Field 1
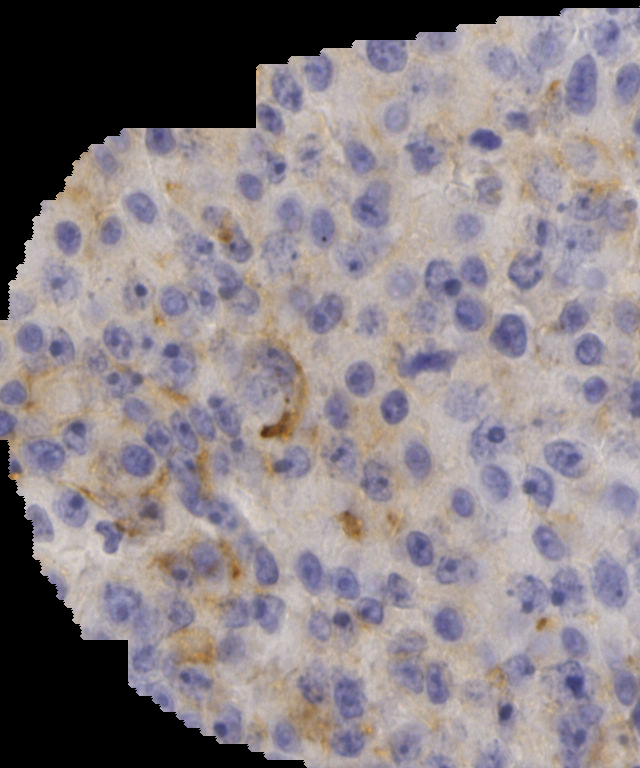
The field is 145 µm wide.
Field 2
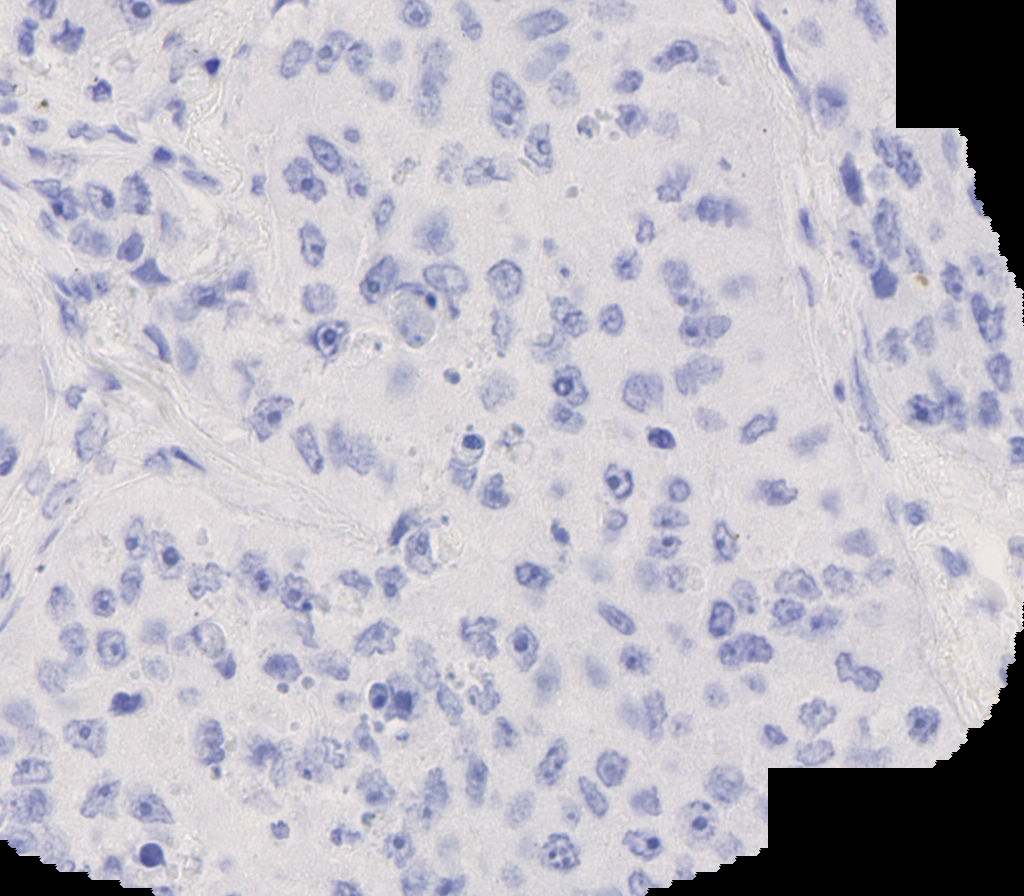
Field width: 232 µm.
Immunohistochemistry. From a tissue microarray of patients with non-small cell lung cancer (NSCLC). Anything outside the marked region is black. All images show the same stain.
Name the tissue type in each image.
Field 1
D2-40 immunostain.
Tumor cells.
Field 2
Tumor cells.